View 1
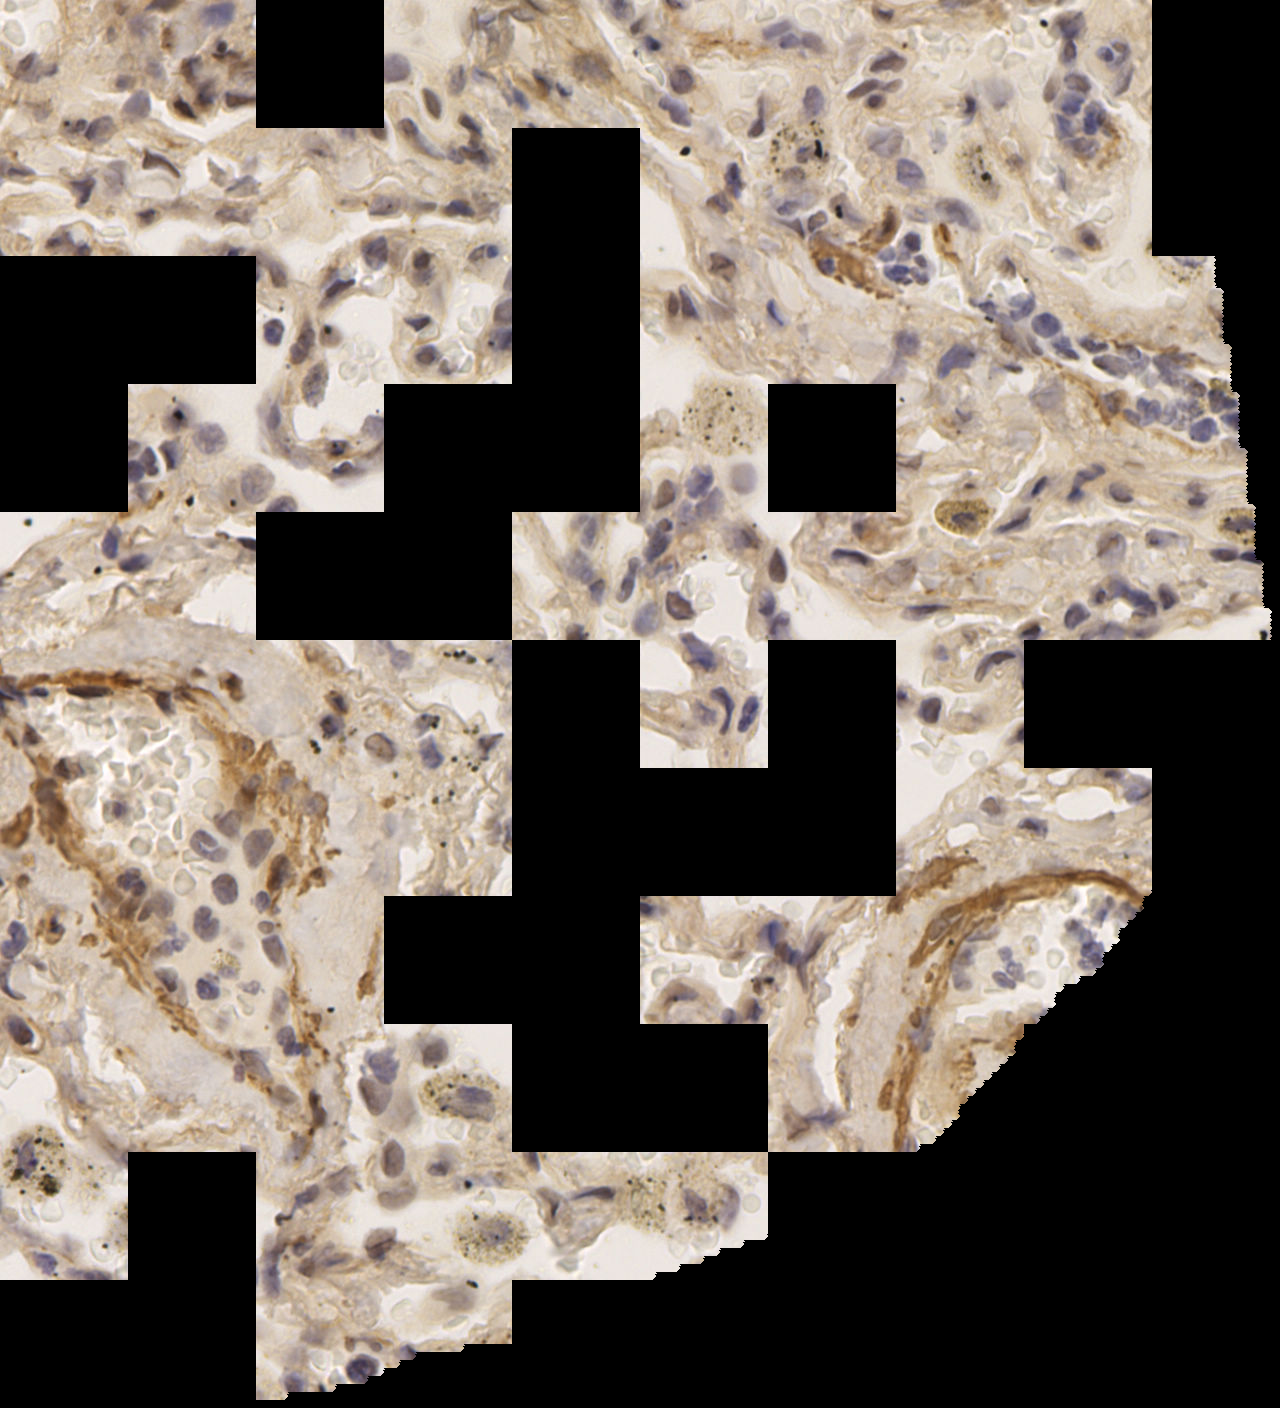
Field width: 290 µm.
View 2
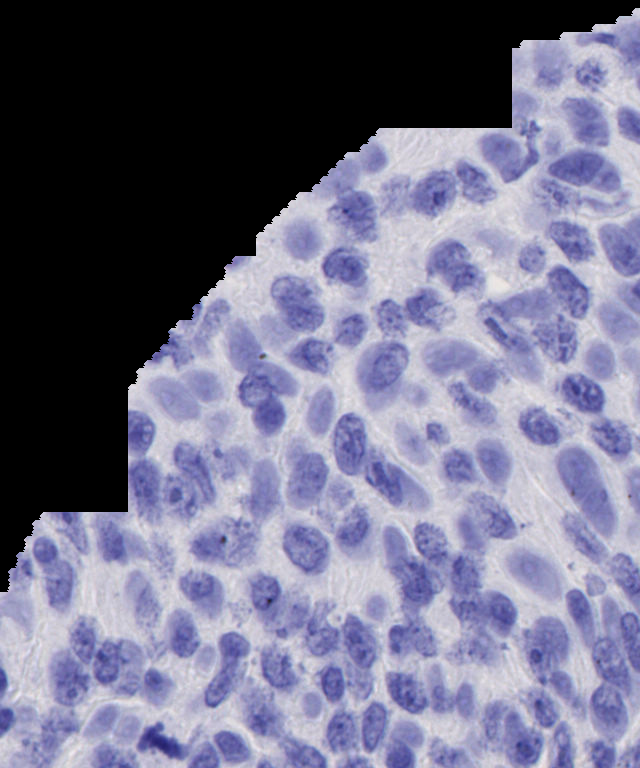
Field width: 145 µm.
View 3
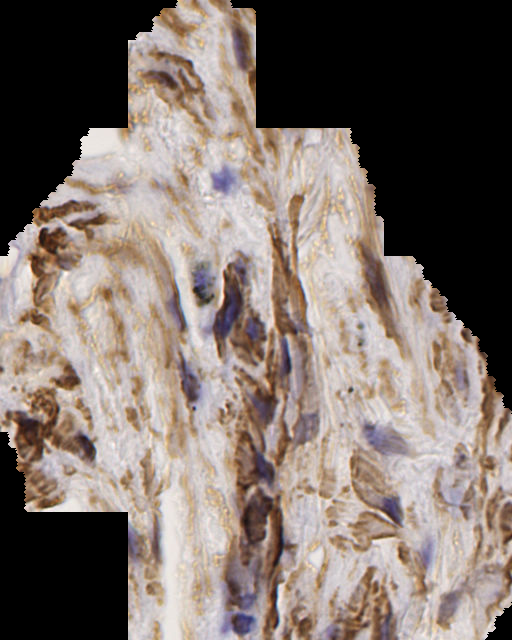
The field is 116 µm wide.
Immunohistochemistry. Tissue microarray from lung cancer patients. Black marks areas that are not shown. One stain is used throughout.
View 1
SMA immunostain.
Alveoli.
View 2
The region was marked as tumor tissue.
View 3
Predominantly stromal tissue.